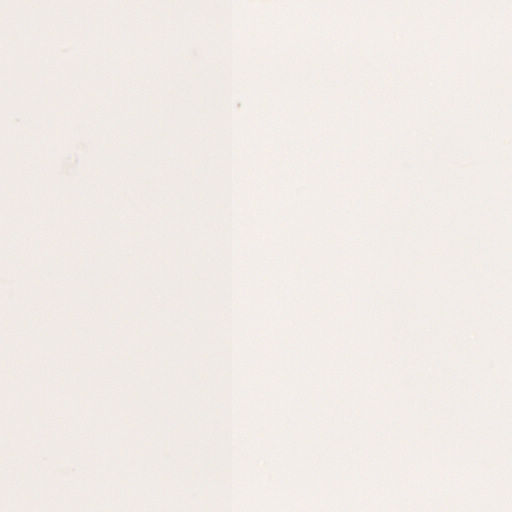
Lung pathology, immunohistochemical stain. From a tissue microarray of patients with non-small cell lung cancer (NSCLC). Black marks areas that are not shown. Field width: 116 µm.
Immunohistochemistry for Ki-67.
Tissue type: background.